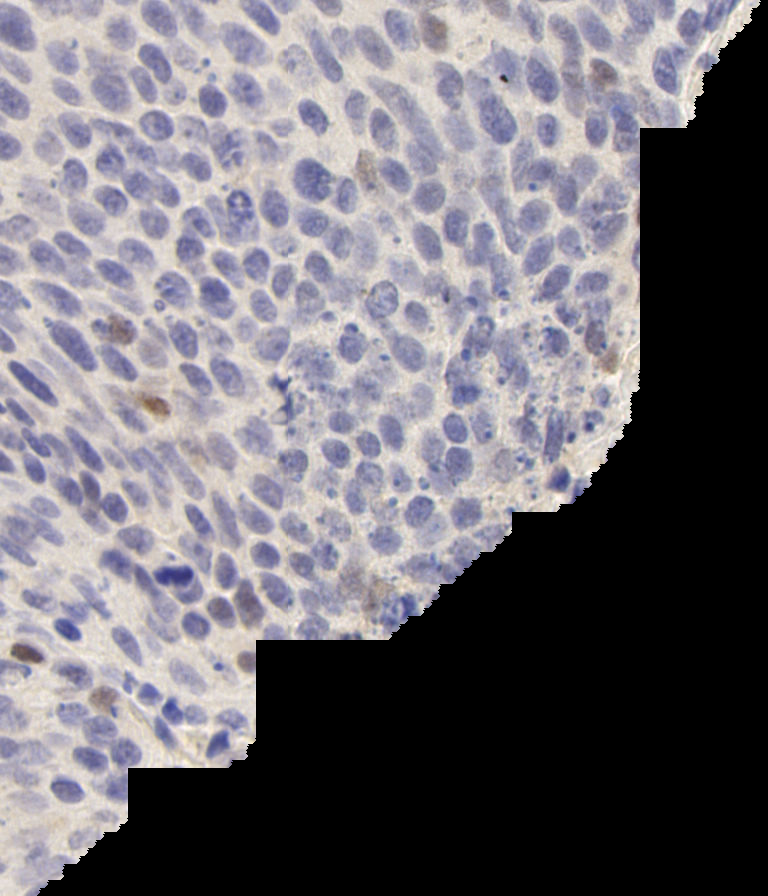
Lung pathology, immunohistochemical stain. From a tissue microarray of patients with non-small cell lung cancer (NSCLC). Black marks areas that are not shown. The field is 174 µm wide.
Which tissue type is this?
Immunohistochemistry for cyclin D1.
Tumor.